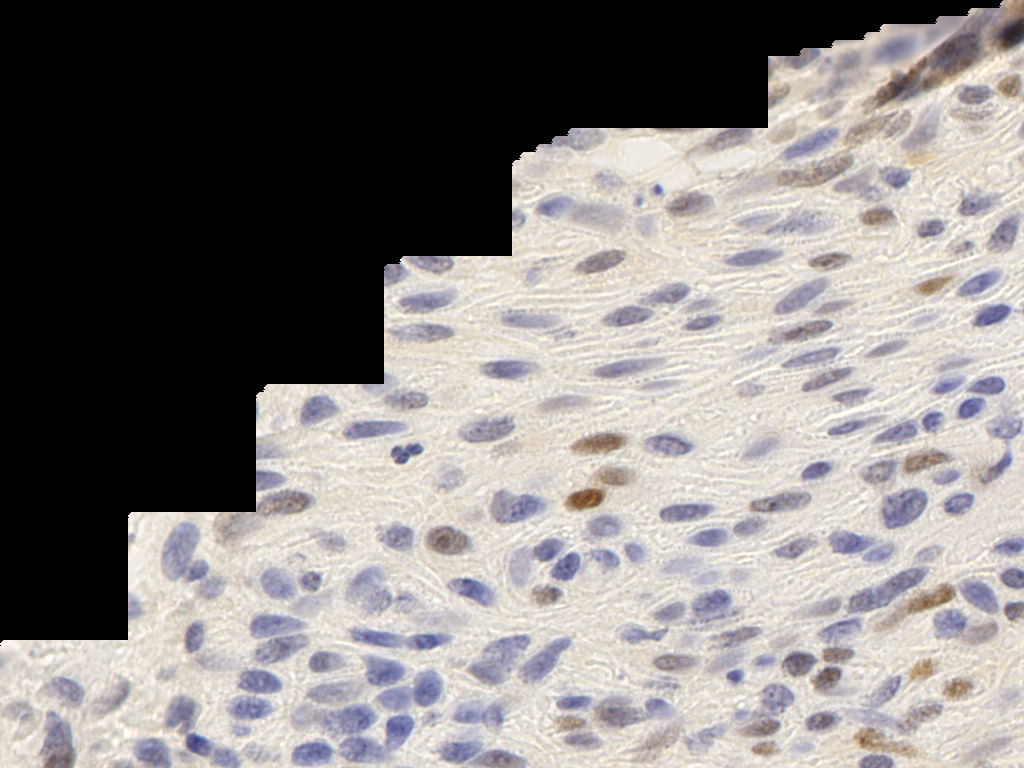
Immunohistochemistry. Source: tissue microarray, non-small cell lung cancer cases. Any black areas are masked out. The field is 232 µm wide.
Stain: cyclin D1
Tissue: tumor